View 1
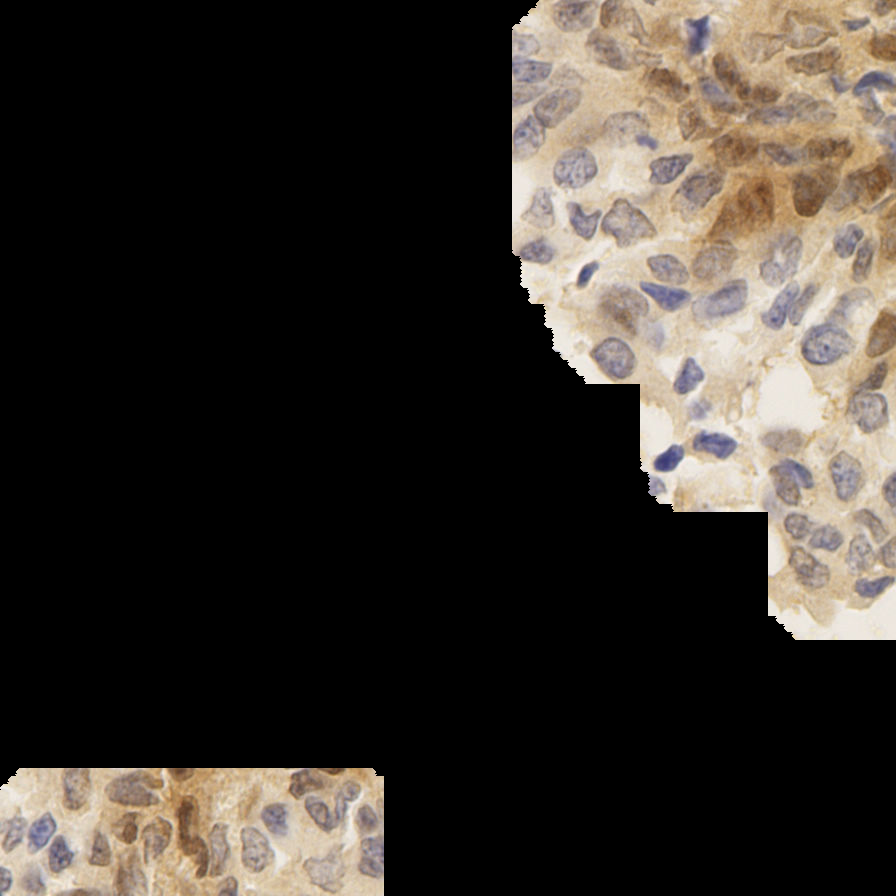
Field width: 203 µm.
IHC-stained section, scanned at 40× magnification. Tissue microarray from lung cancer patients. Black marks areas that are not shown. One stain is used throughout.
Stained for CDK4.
Predominantly tumor.
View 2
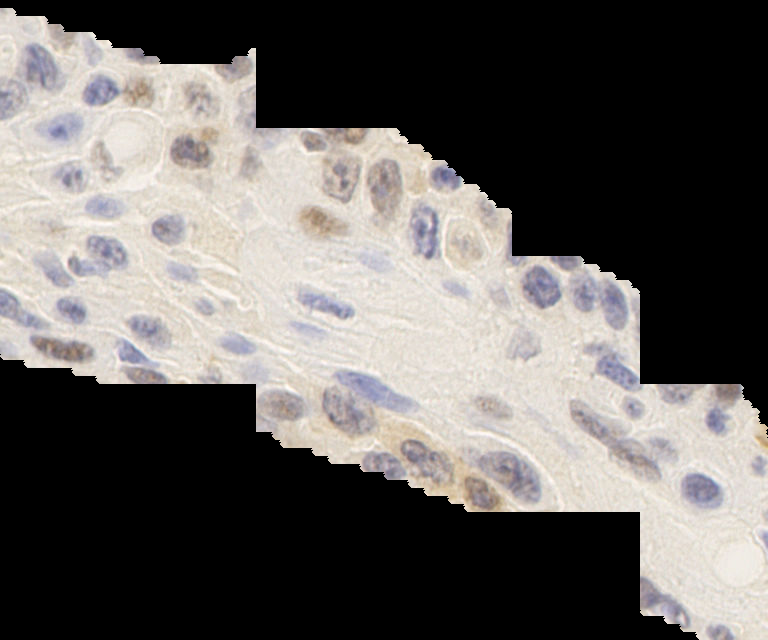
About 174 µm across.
This field shows tumor.